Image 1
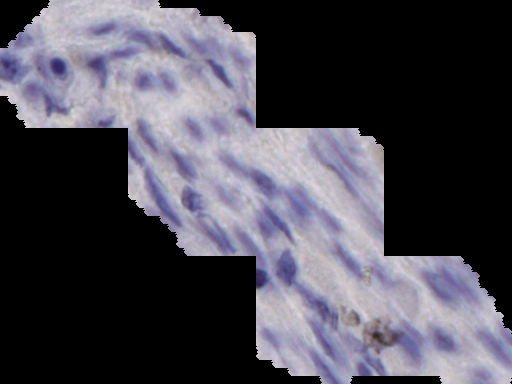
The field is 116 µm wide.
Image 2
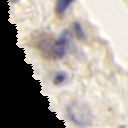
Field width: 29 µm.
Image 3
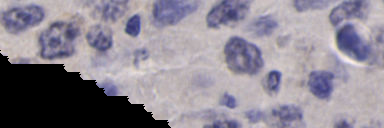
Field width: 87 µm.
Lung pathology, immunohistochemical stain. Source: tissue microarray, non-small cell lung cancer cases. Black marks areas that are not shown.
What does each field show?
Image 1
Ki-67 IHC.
Stromal tissue.
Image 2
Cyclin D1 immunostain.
Alveolar tissue.
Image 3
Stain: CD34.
Tumor.